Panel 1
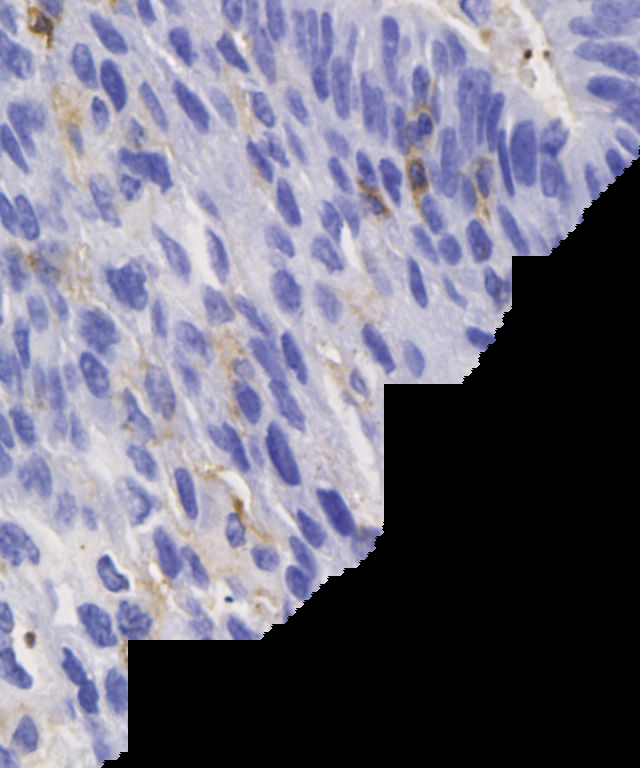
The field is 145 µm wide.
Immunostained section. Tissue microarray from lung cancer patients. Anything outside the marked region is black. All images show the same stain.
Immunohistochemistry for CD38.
The field consists mainly of tumor tissue.
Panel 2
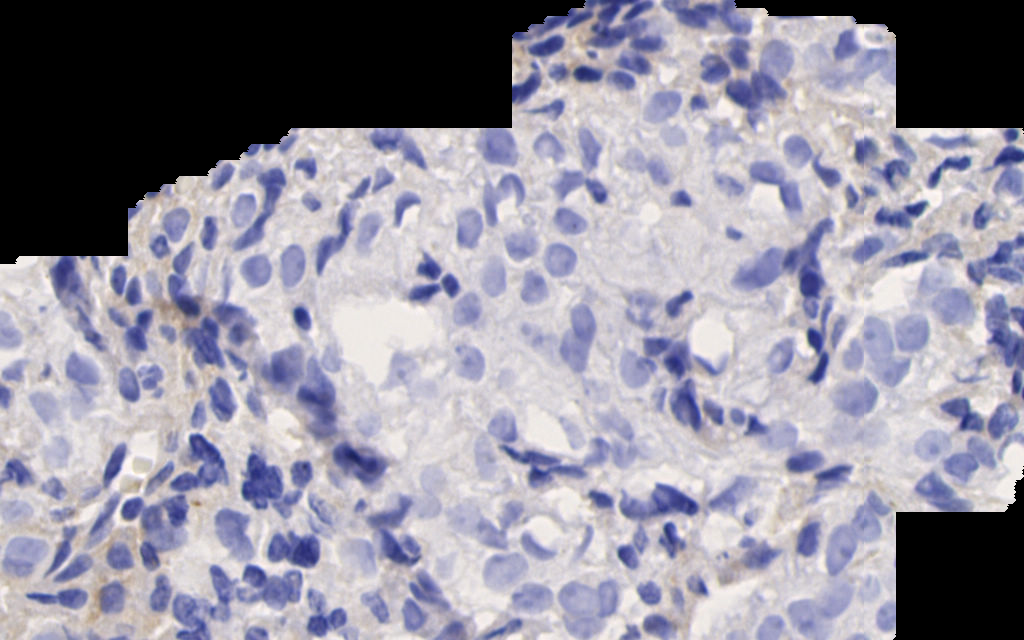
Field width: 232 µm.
Predominantly tumor tissue.